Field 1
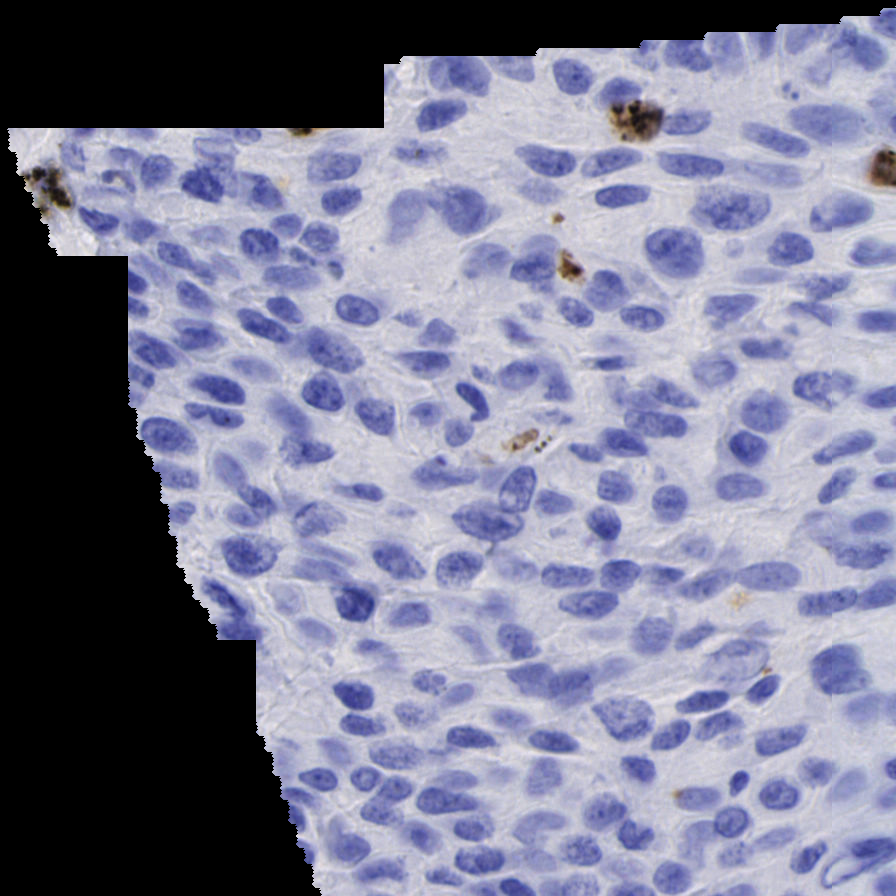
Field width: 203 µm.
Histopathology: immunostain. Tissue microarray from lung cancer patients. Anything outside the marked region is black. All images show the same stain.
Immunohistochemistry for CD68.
{"tissue": "tumor"}
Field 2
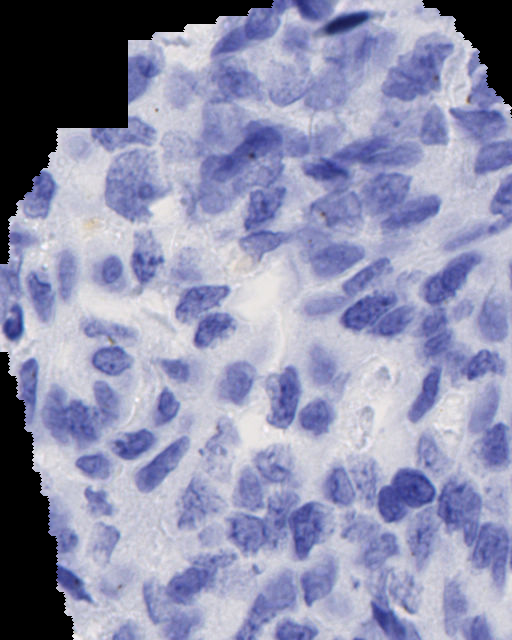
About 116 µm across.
{"tissue": "tumor"}
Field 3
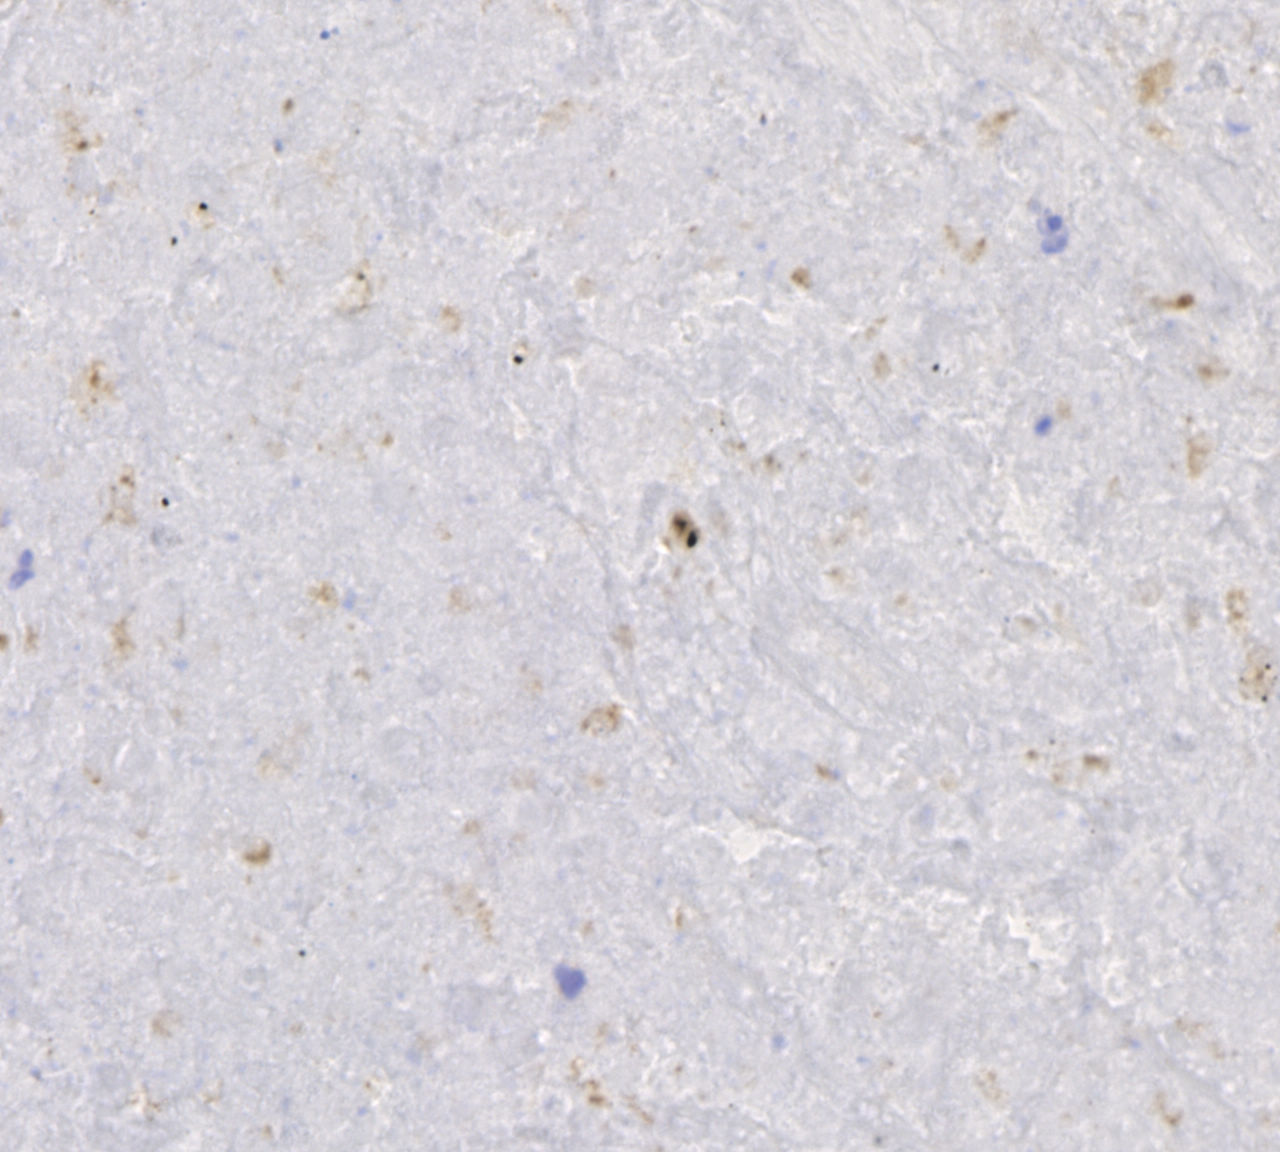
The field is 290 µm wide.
{"tissue": "necrosis"}